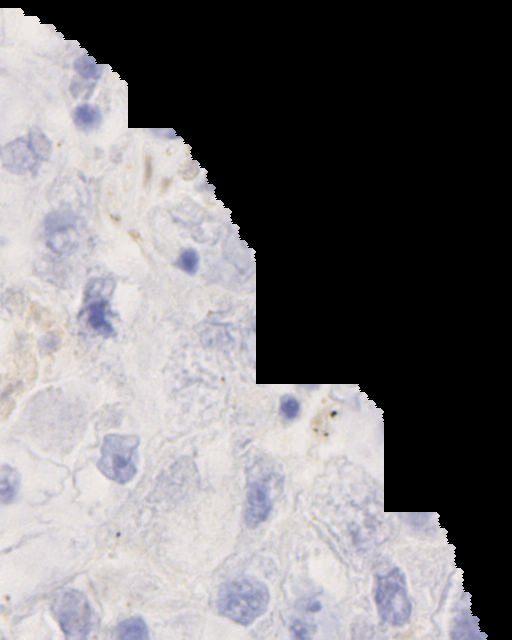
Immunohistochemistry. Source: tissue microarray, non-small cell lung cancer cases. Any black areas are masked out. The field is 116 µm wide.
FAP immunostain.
This field shows tumor.